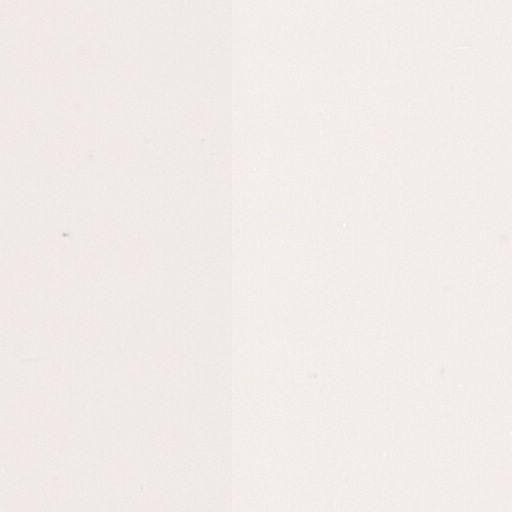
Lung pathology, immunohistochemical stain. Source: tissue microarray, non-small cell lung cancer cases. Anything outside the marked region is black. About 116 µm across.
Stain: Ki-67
Tissue: background